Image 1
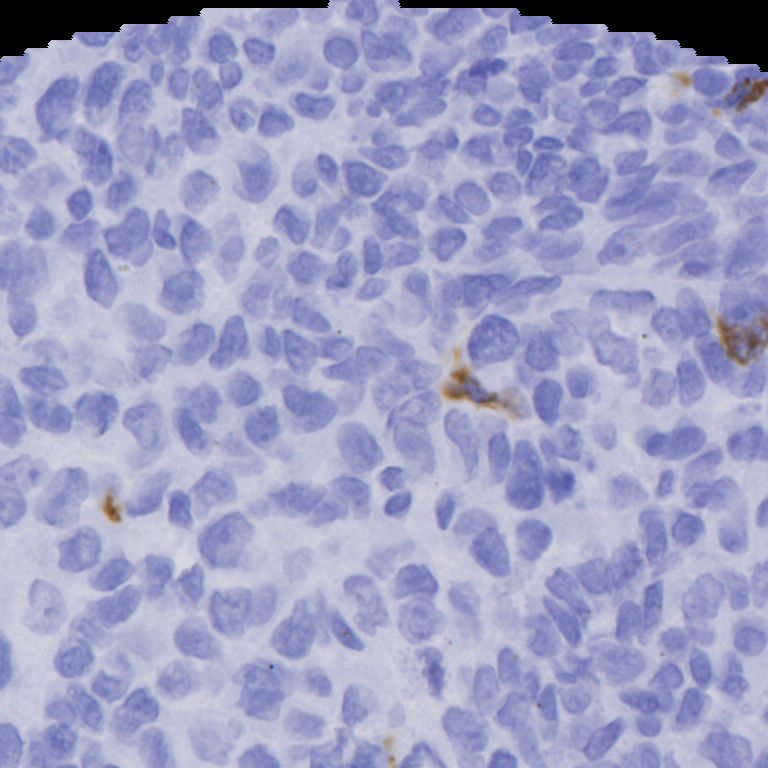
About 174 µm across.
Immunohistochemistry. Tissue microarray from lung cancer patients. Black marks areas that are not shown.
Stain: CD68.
The field consists mainly of tumor cells.
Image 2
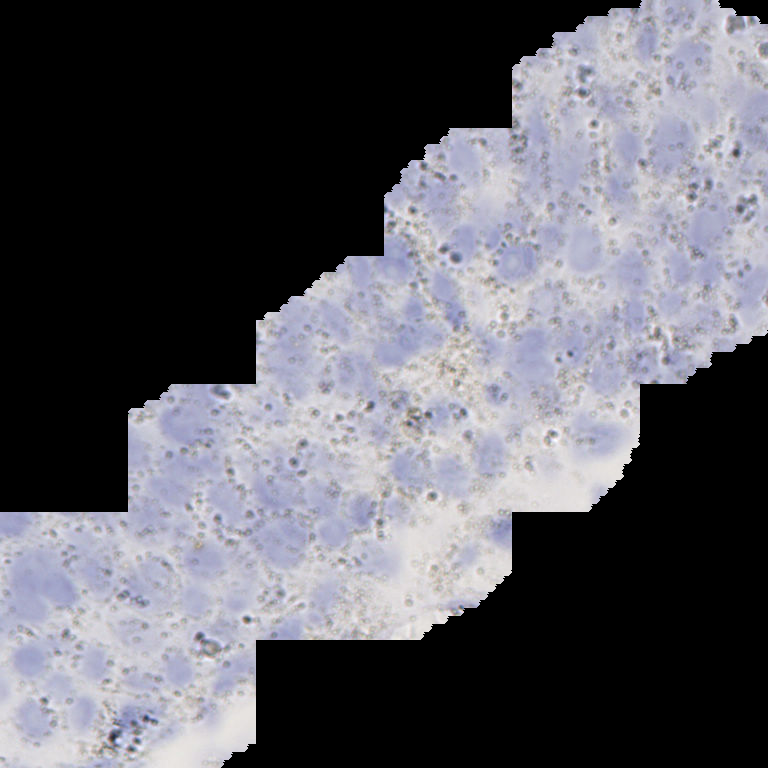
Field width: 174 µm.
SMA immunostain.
Tissue type: tumor cells.
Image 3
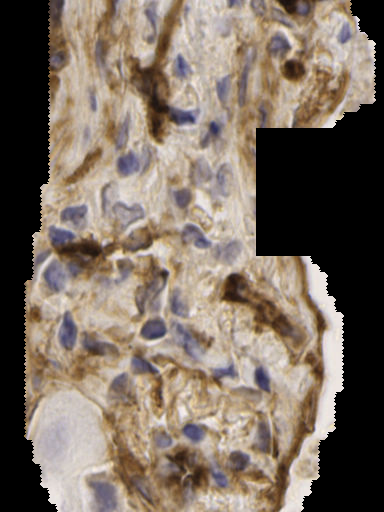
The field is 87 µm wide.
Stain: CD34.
Predominantly stroma.
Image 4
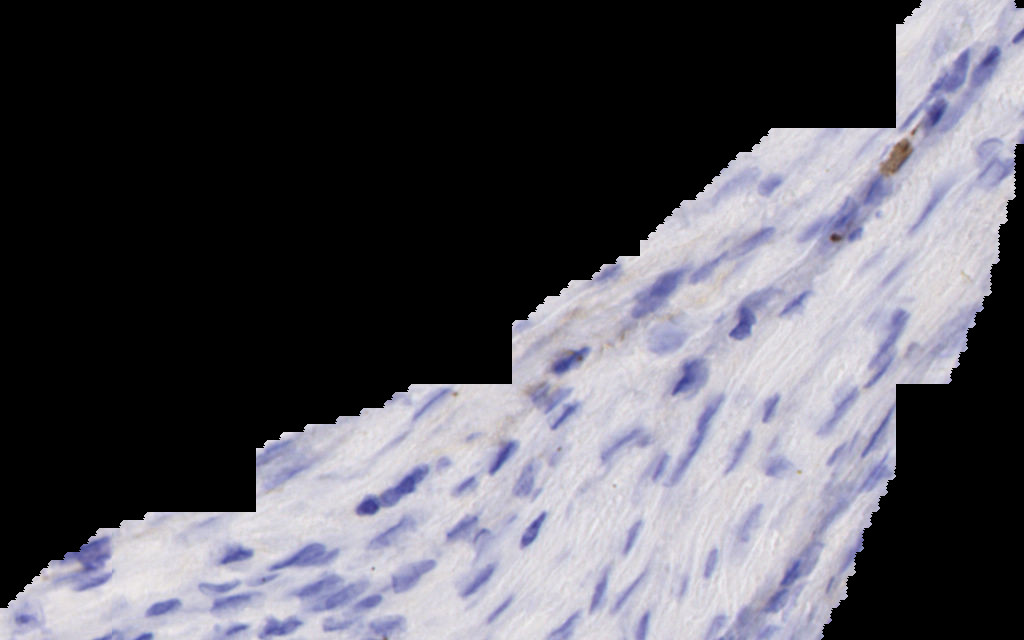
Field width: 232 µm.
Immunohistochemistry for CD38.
Tissue type: stroma.